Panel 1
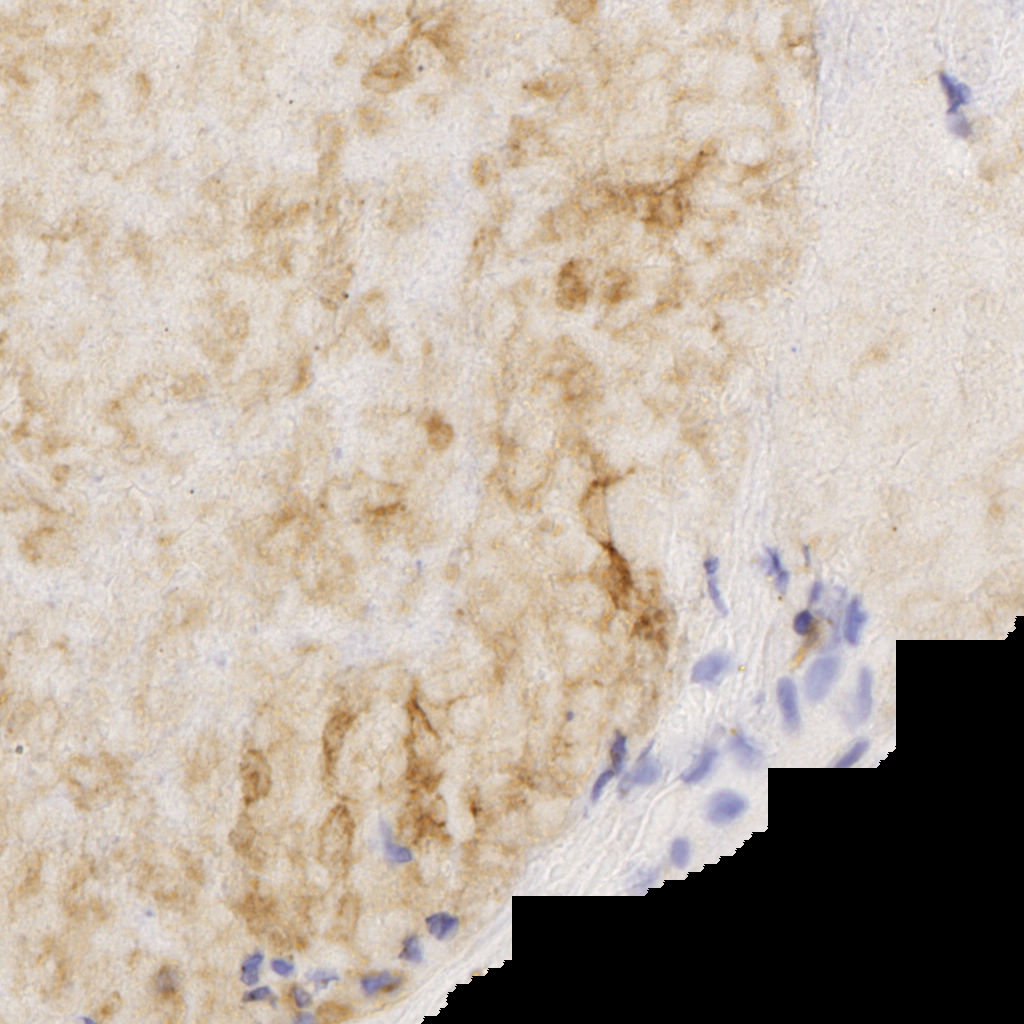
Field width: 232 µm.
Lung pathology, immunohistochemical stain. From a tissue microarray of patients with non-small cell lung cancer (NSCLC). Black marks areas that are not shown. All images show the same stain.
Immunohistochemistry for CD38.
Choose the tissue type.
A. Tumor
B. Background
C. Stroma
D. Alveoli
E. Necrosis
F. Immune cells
E. Necrosis
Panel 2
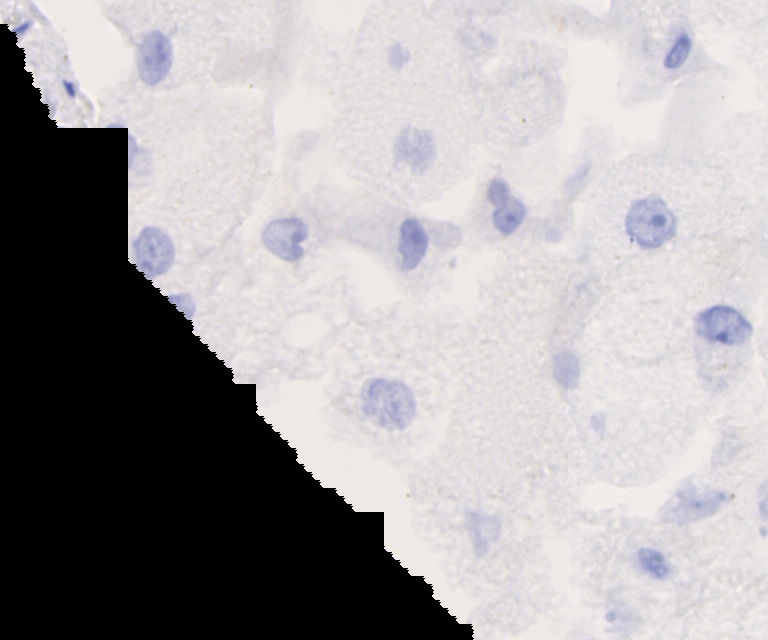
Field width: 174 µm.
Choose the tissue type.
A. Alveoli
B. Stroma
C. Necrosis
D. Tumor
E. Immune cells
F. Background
D. Tumor